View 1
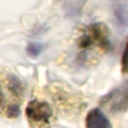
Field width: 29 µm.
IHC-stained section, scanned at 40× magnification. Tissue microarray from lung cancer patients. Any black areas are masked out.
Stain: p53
Tissue: alveoli
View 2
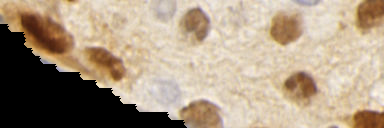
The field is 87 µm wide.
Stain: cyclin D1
Tissue: tumor
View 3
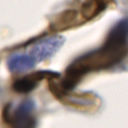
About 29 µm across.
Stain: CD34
Tissue: alveoli
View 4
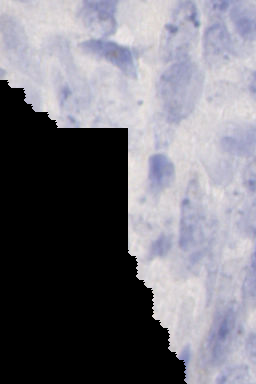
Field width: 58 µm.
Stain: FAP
Tissue: tumor
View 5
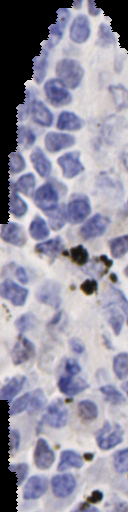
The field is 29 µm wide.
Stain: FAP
Tissue: immune cells
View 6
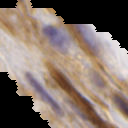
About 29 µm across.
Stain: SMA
Tissue: stroma